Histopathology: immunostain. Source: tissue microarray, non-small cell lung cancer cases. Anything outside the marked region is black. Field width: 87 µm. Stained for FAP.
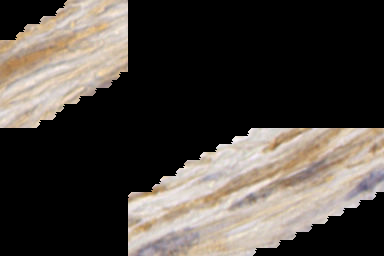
The region was marked as stromal tissue.